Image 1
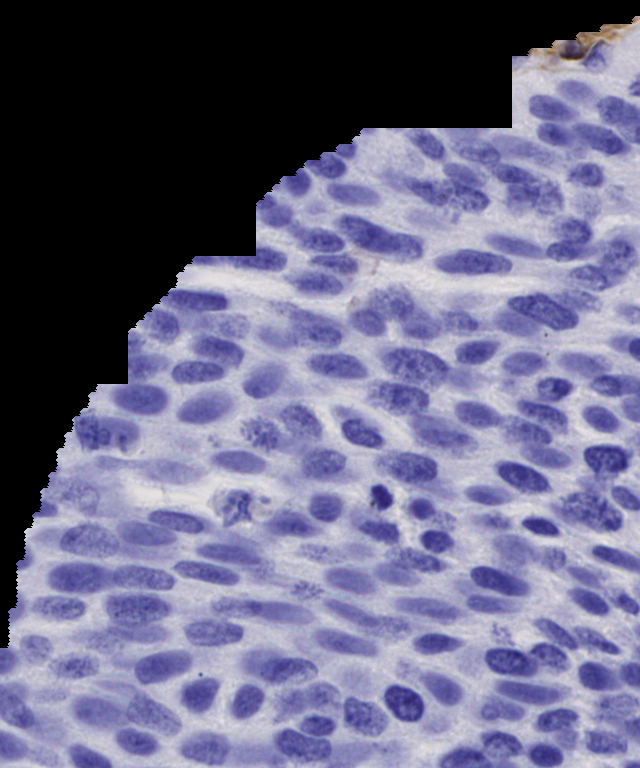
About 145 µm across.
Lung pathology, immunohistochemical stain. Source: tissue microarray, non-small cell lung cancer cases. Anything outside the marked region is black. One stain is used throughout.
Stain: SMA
Tissue: tumor
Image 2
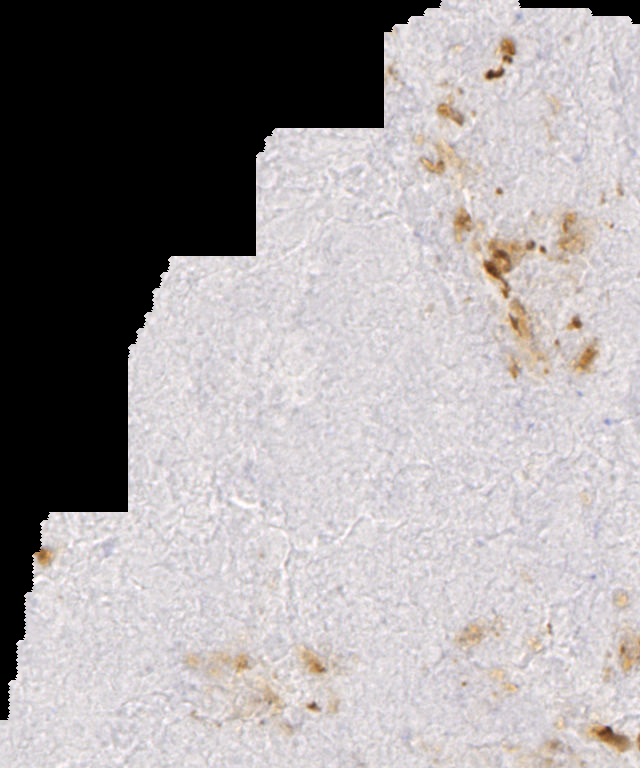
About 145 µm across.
Tissue: necrosis
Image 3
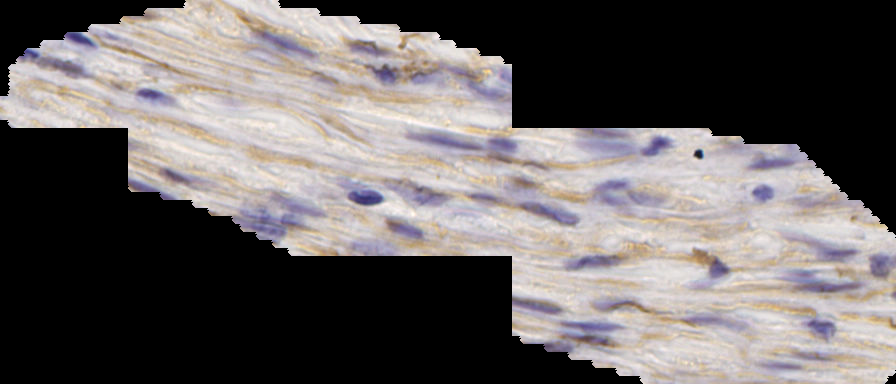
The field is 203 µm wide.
Tissue: stroma
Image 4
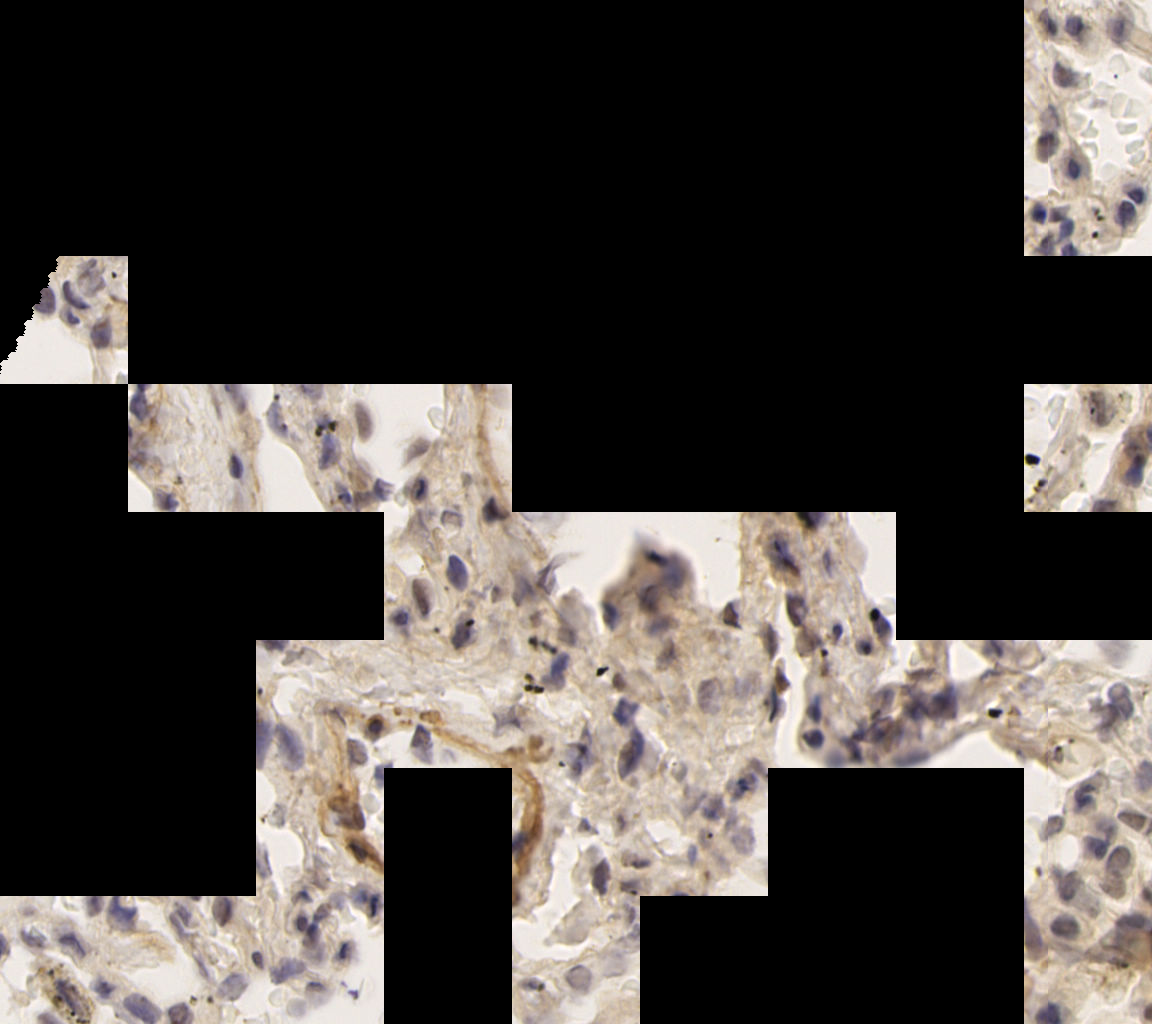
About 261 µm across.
Tissue: alveoli